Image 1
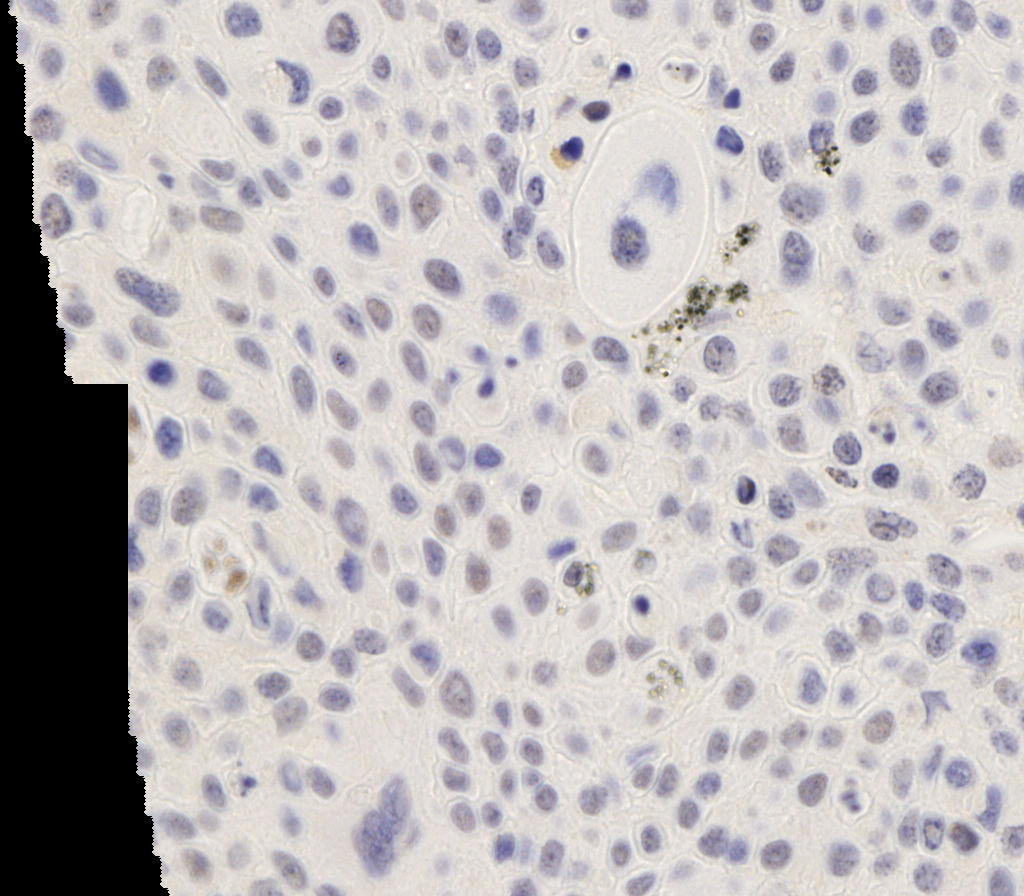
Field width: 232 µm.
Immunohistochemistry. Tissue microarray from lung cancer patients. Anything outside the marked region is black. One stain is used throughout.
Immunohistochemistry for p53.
This field shows tumor.
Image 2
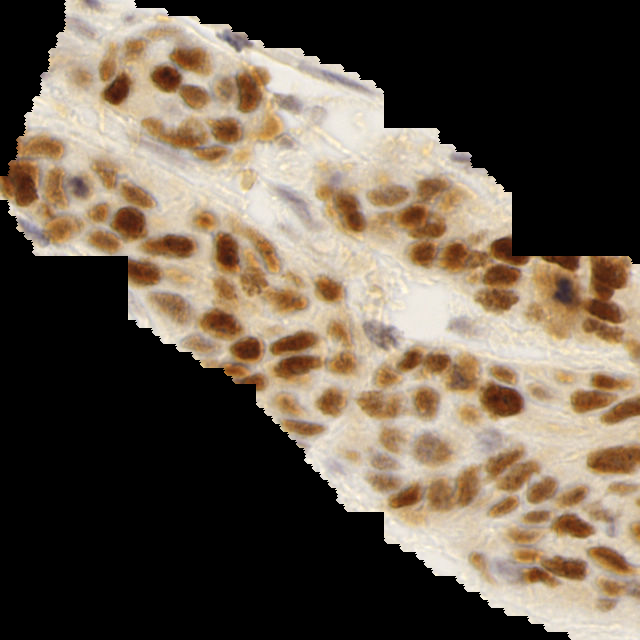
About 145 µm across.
Tumor.